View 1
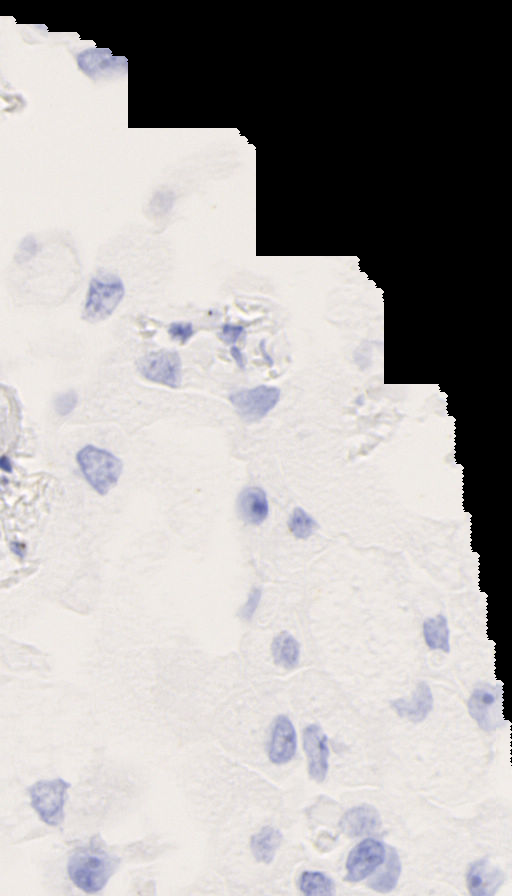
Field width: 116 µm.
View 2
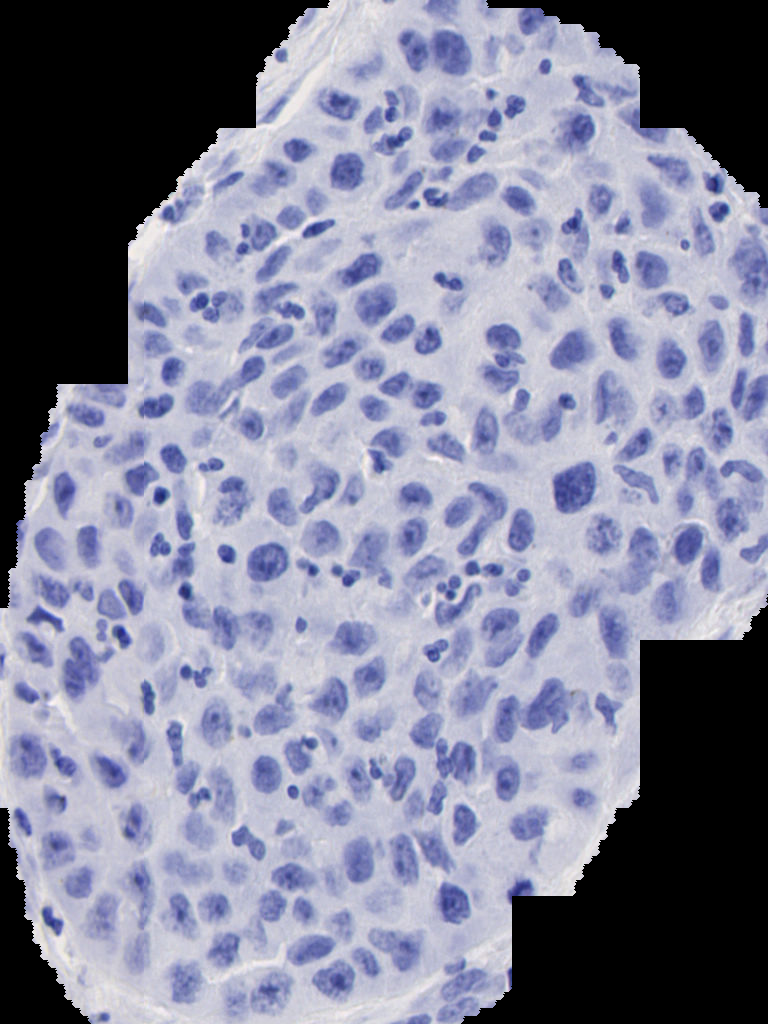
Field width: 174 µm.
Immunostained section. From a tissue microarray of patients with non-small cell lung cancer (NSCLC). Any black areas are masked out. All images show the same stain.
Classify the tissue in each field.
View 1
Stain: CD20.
Tumor tissue.
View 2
Tumor tissue.